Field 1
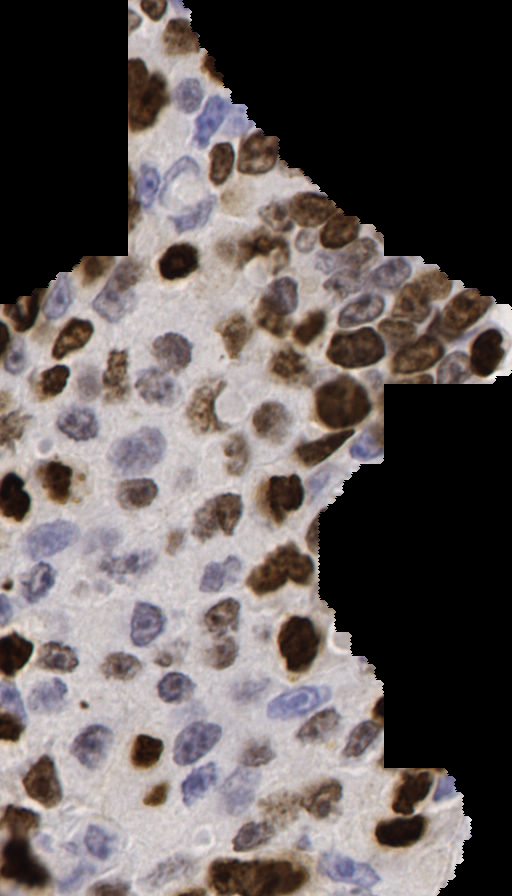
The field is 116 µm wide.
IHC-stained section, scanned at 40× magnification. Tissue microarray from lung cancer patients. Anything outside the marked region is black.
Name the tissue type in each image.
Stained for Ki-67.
Tumor.
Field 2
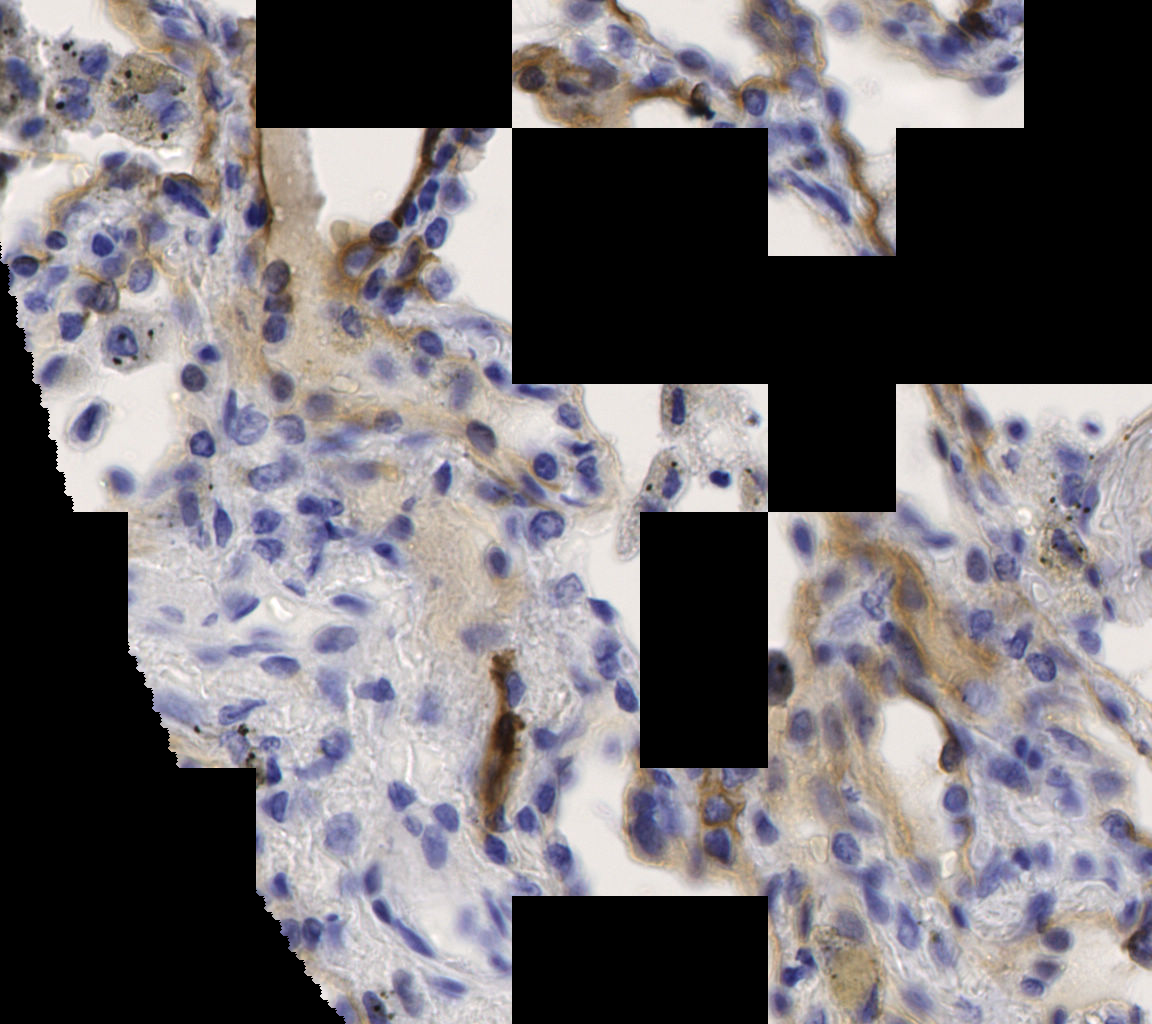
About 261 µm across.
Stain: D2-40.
Alveoli.
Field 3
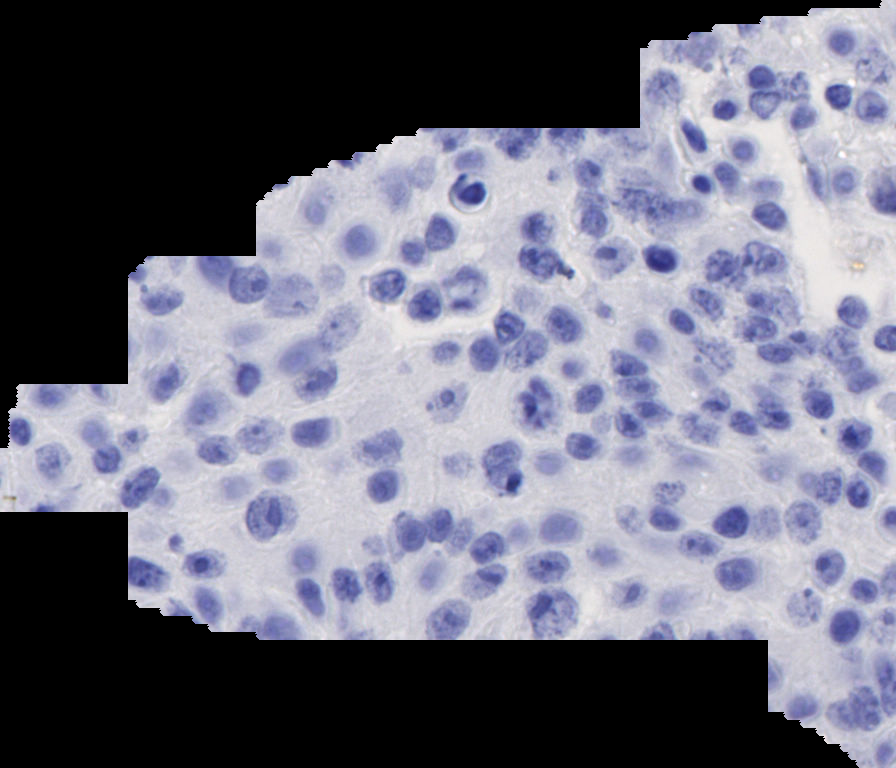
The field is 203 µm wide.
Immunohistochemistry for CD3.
Tumor.